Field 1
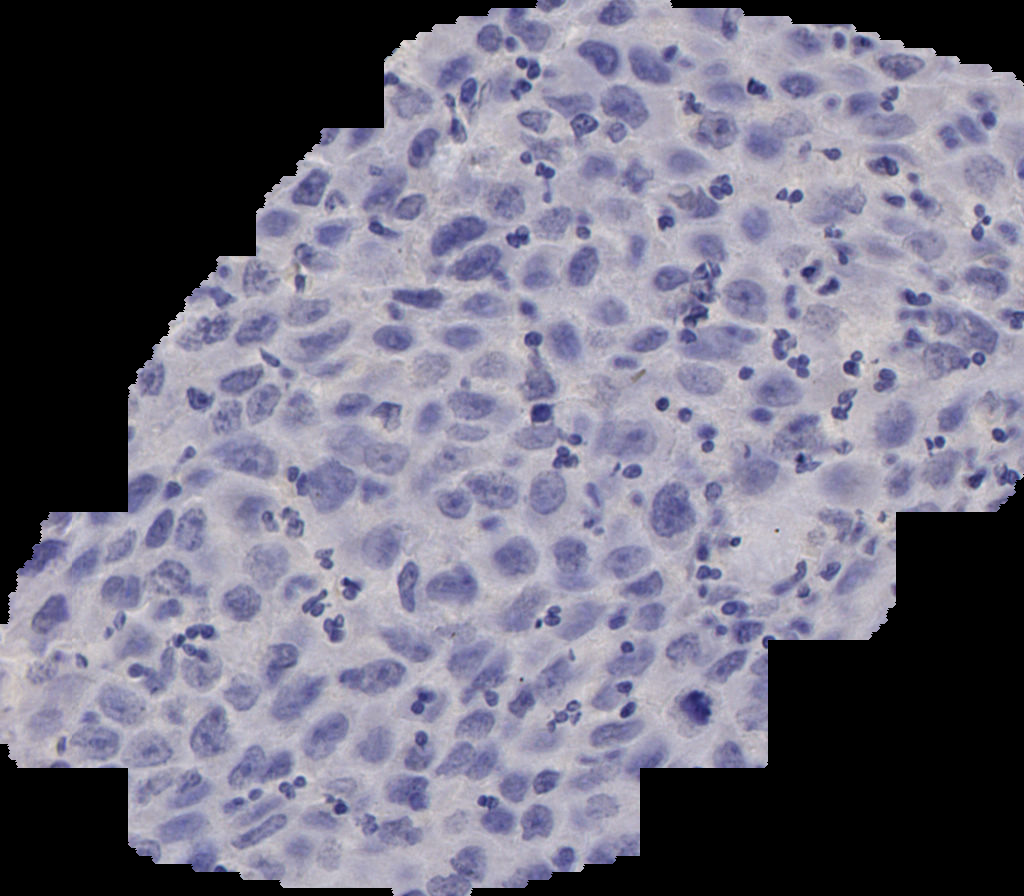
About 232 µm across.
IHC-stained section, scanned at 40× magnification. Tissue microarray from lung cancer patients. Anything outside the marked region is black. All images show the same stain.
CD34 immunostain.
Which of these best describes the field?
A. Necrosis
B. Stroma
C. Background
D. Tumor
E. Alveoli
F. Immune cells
D. Tumor
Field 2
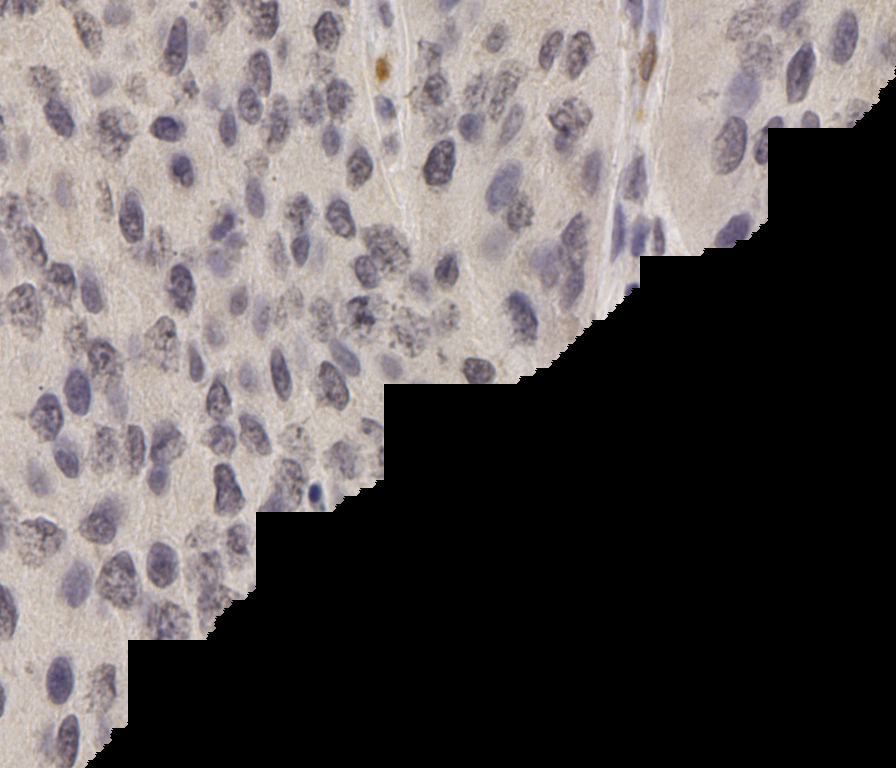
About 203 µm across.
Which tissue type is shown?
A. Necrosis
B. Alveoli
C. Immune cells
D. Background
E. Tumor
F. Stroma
E. Tumor